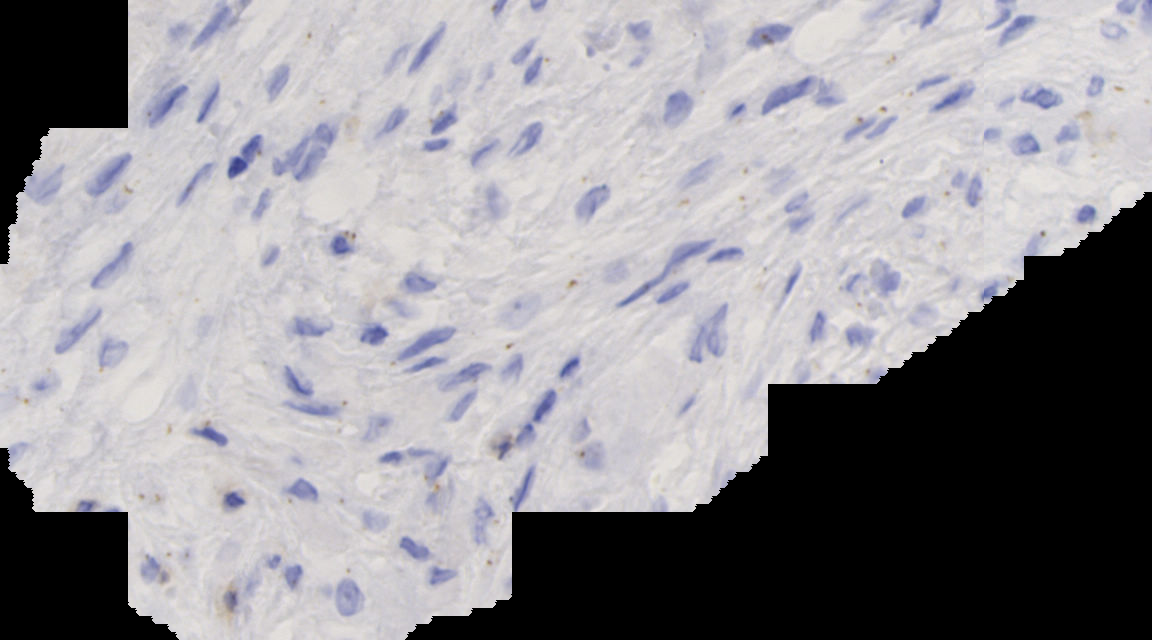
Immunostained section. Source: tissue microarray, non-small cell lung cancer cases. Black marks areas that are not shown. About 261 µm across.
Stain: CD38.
This field shows stromal tissue.